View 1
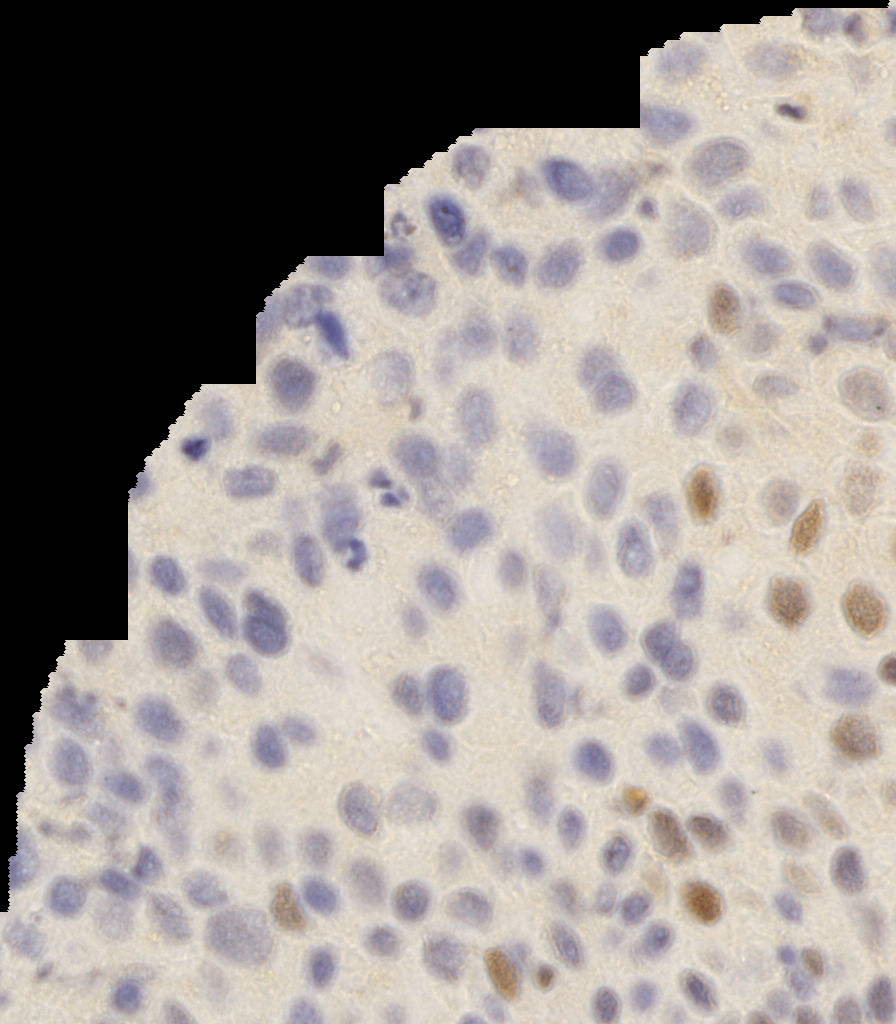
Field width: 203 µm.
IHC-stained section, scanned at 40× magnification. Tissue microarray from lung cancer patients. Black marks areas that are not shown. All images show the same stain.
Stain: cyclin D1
Tissue: tumor
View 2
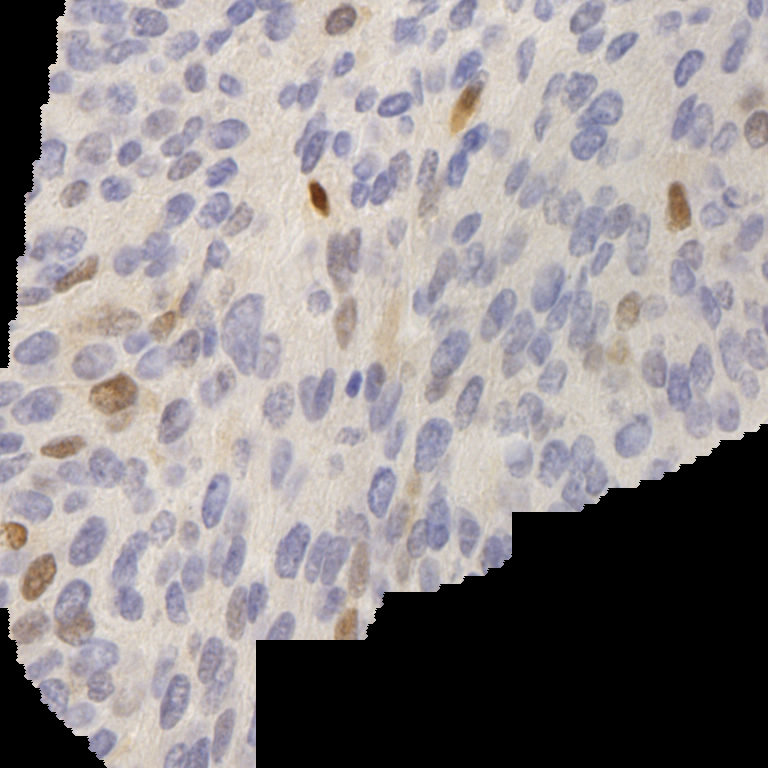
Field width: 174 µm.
Tissue: tumor